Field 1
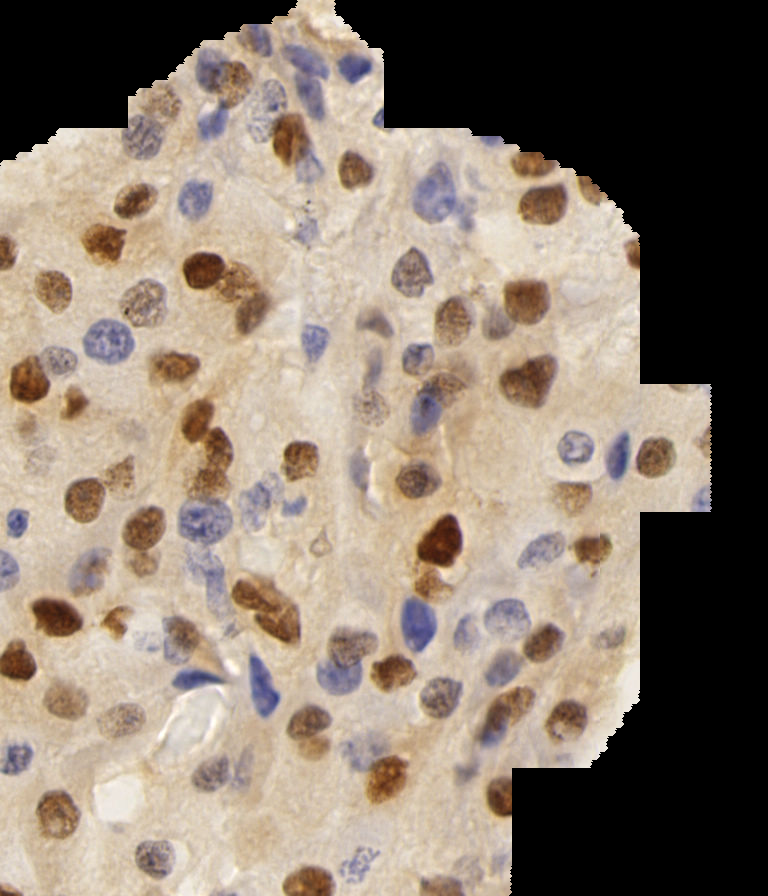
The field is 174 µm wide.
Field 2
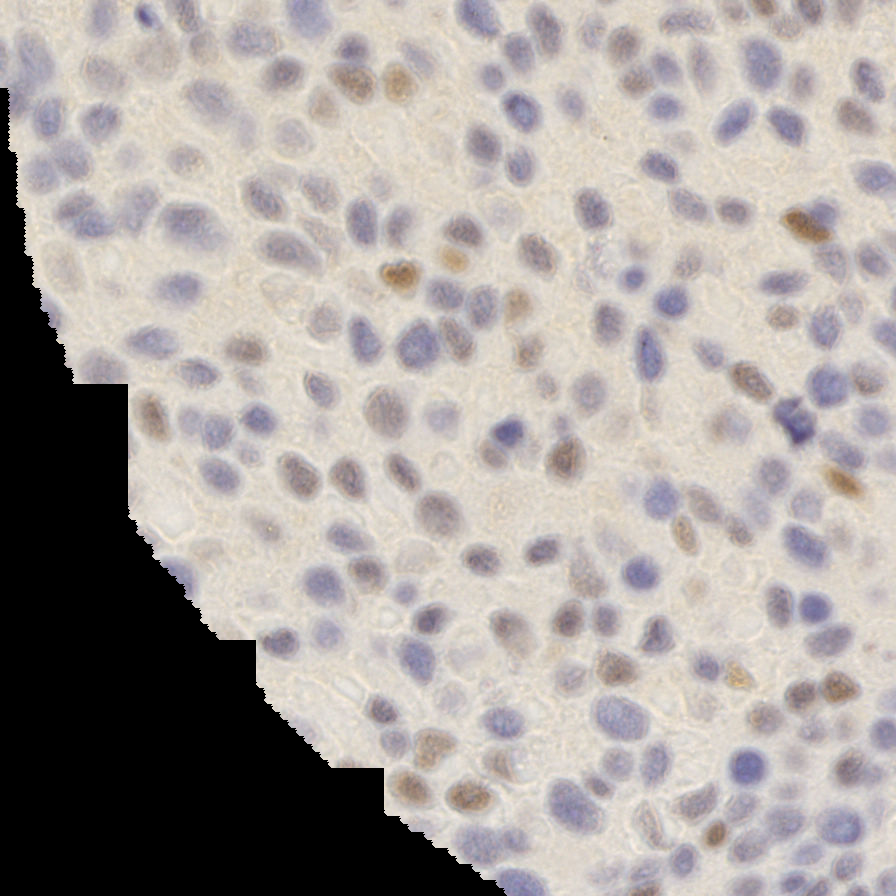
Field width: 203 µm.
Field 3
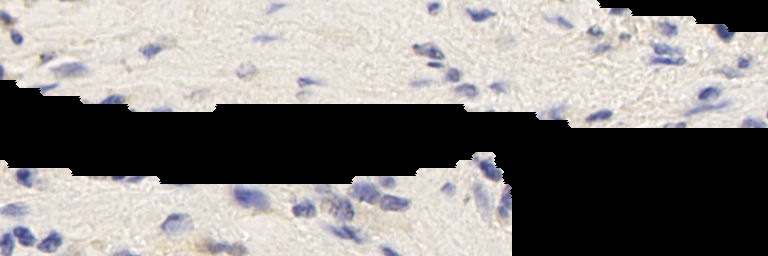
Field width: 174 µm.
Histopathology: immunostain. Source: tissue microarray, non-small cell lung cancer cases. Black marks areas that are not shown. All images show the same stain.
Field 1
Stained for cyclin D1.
This field shows tumor tissue.
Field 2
Tissue type: tumor tissue.
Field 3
Predominantly stroma.